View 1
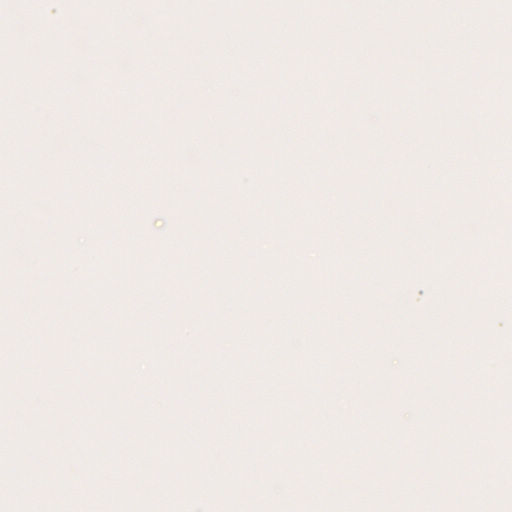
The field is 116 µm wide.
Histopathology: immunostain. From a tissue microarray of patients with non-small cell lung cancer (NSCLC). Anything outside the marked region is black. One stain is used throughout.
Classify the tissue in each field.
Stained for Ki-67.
Background.
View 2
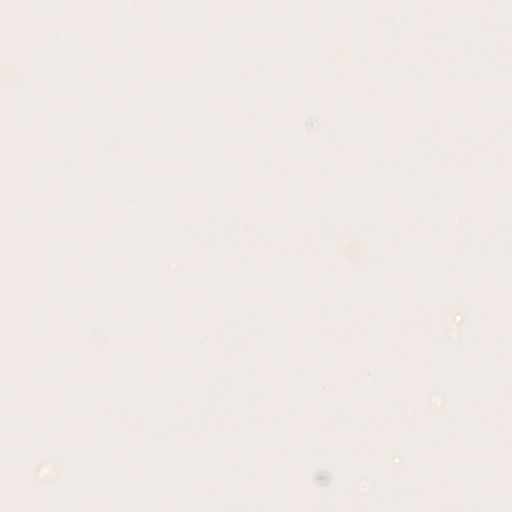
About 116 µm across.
Background.